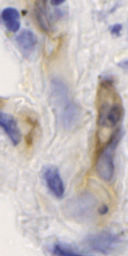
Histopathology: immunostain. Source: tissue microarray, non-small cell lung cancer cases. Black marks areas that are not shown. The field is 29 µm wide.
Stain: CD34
Tissue: alveoli